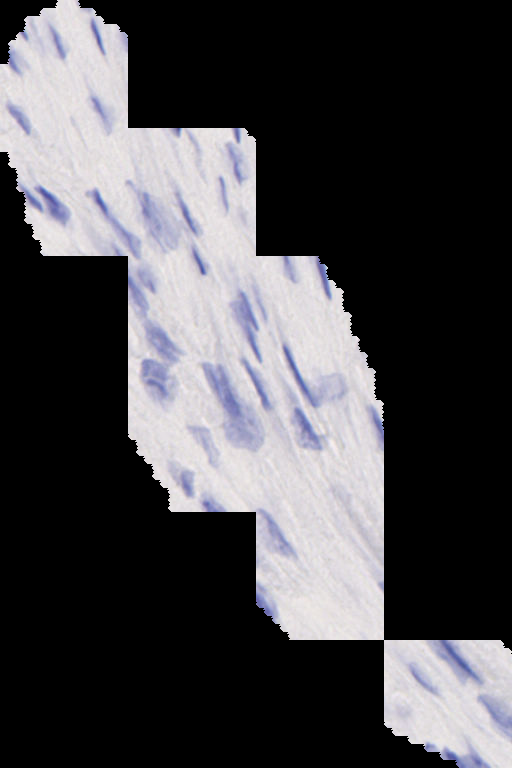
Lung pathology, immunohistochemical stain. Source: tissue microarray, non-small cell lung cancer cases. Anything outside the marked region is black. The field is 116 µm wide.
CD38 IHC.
Stromal tissue.